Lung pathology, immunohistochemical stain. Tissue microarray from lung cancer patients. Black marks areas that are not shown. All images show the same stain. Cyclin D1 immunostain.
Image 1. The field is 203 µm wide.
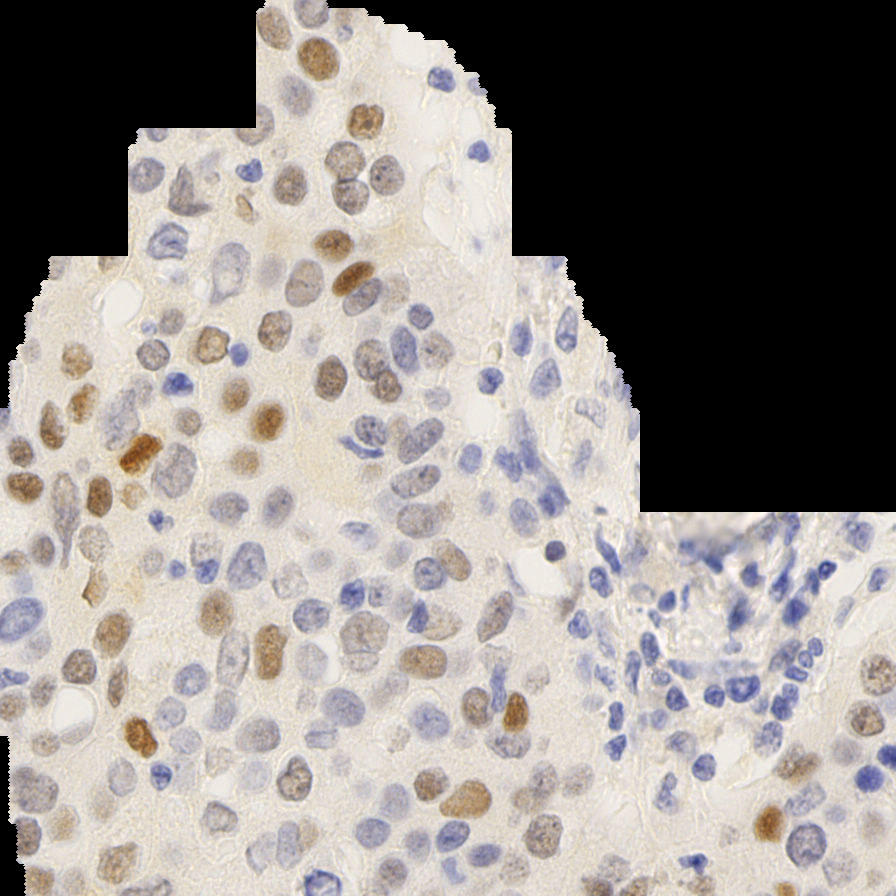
Tissue type: tumor.
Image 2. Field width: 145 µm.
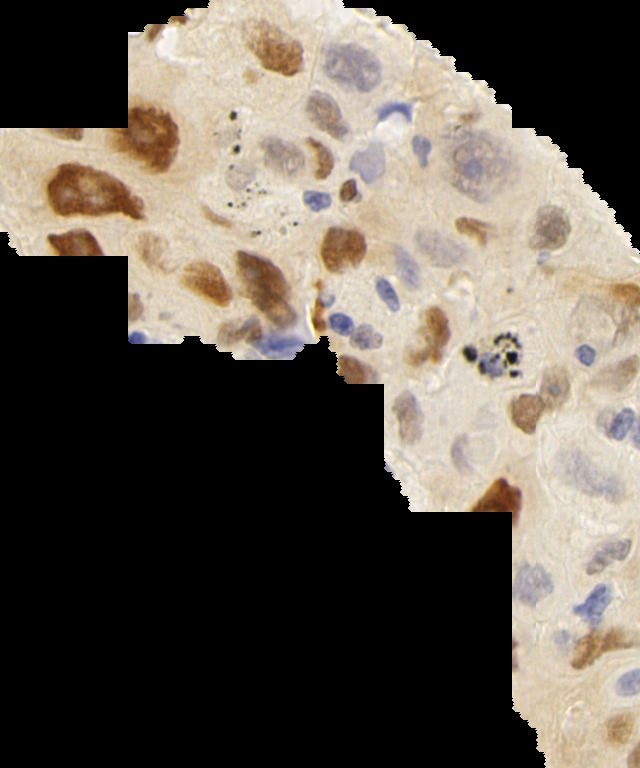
The field consists mainly of tumor.